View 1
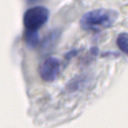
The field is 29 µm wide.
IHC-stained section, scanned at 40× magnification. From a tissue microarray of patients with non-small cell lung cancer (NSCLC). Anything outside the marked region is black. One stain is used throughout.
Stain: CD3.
{"tissue": "alveoli"}
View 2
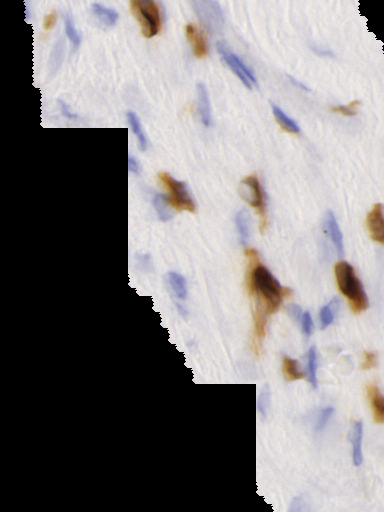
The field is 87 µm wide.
{"tissue": "stroma"}